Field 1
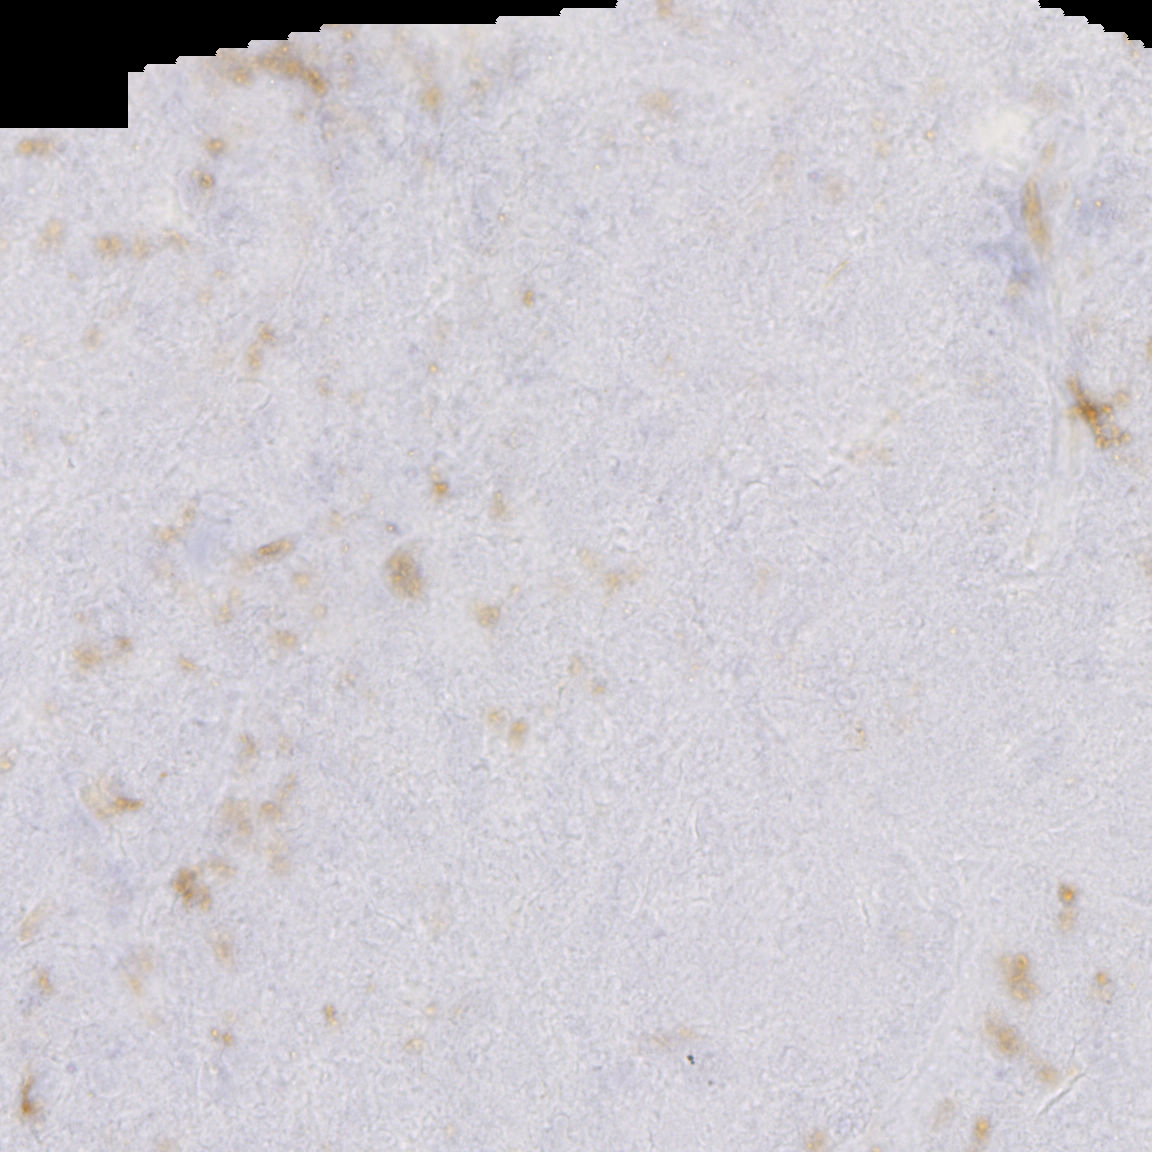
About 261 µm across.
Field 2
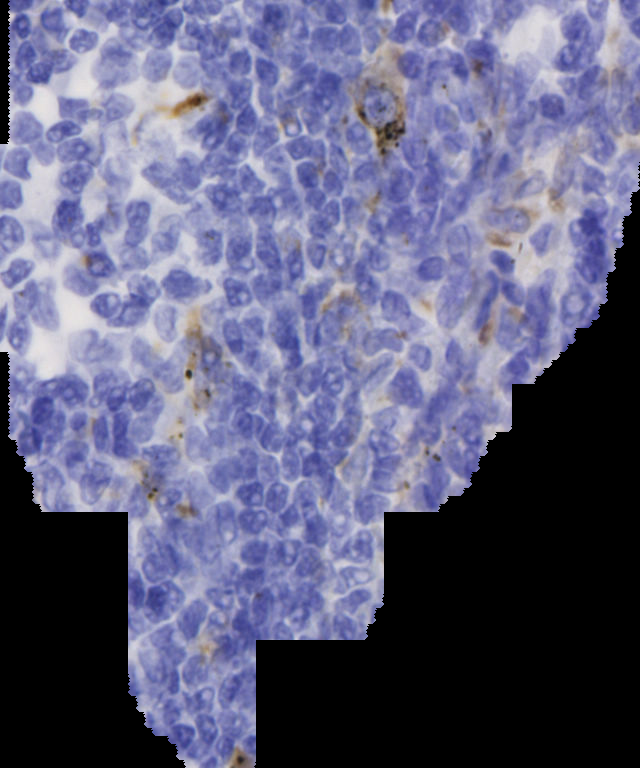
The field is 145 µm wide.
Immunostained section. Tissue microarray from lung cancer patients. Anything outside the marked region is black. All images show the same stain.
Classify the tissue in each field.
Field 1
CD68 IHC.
Necrotic tissue.
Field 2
Immune cells.